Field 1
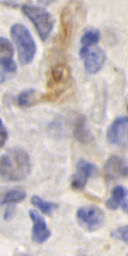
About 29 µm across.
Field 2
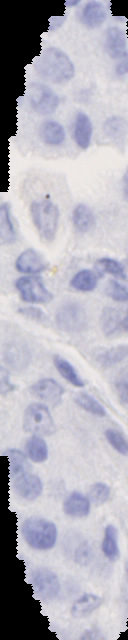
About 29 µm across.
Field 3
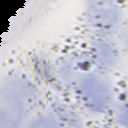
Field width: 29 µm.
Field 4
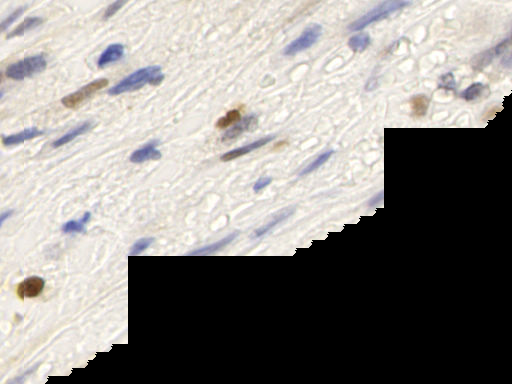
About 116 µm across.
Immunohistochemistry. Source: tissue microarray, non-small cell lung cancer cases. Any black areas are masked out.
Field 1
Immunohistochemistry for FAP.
The region was marked as alveolar tissue.
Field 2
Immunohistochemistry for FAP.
Tissue type: tumor.
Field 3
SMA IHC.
Tumor.
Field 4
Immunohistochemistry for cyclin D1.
The region was marked as stroma.